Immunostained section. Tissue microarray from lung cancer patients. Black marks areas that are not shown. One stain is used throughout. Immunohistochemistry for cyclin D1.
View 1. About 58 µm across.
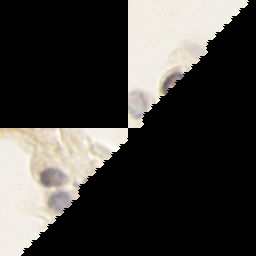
Tissue: alveoli
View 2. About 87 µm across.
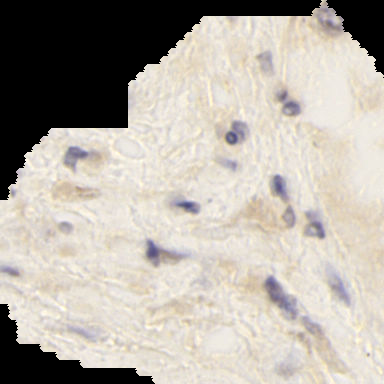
Tissue: stroma
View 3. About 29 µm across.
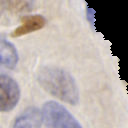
Tissue: tumor